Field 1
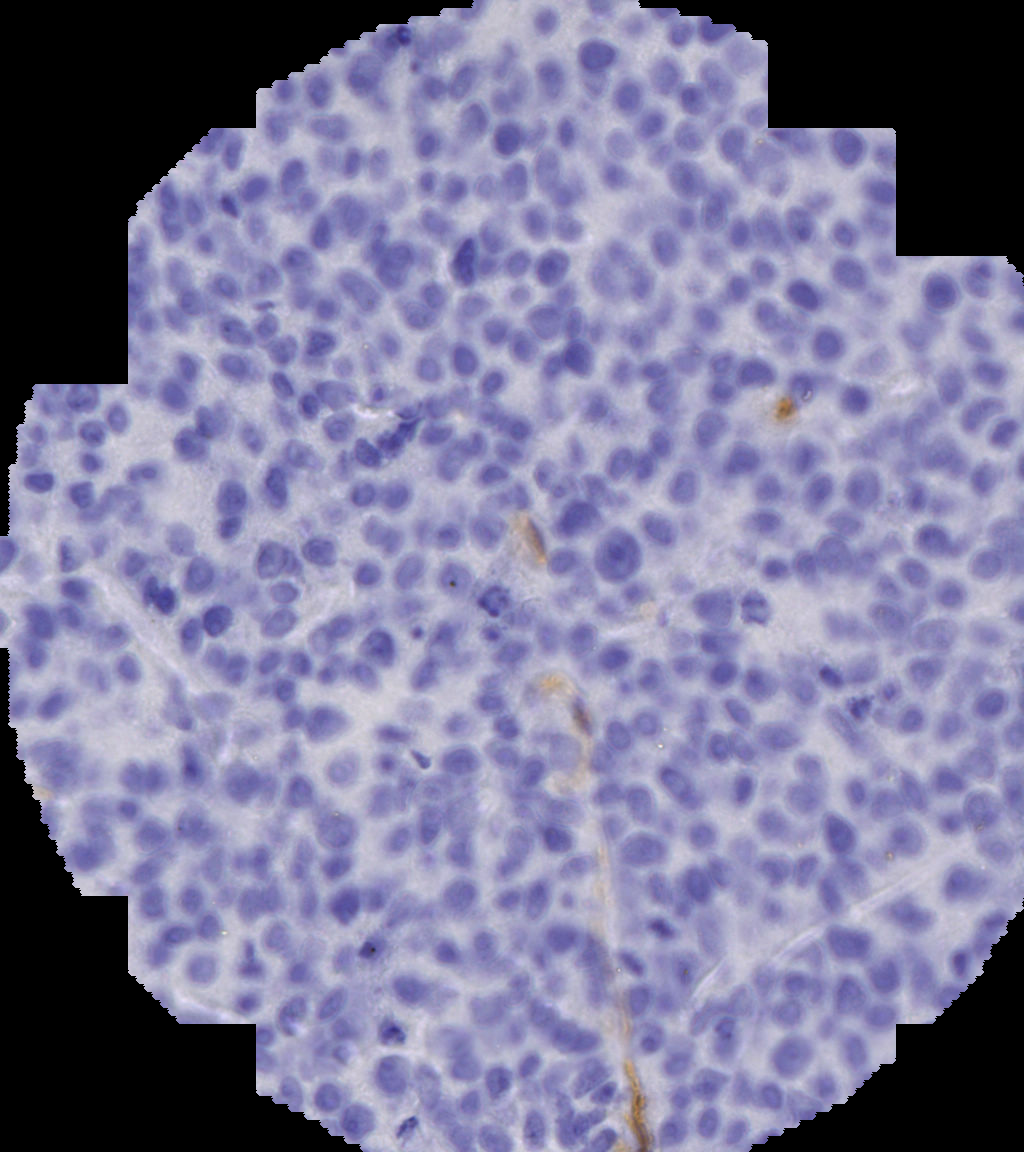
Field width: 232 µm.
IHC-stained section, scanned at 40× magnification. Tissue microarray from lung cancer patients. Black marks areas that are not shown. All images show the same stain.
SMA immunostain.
This field shows tumor.
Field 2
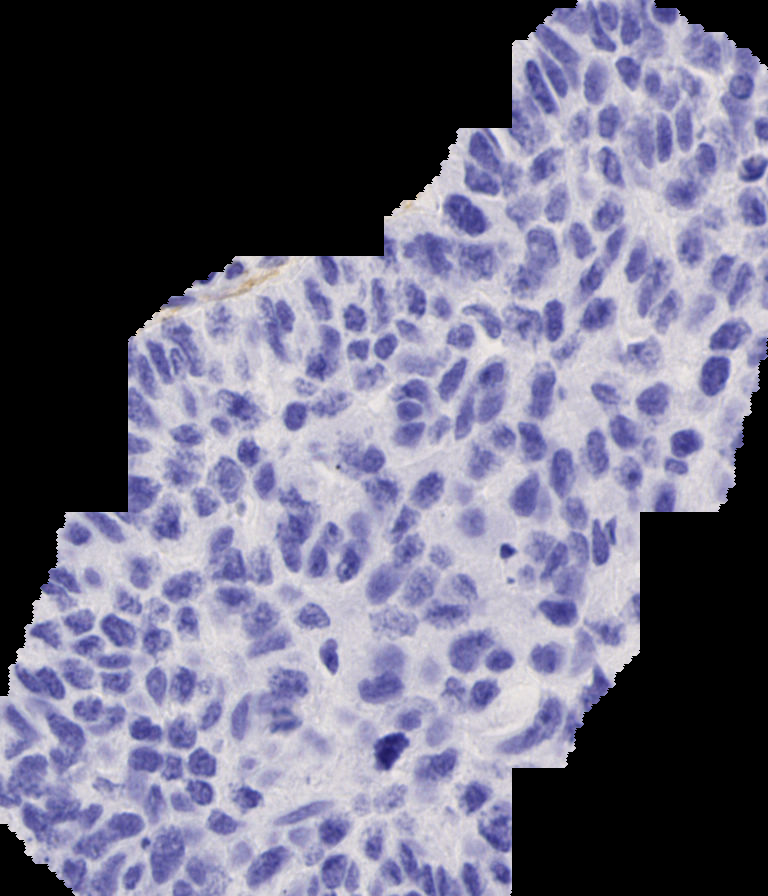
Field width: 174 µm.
Tissue type: tumor.
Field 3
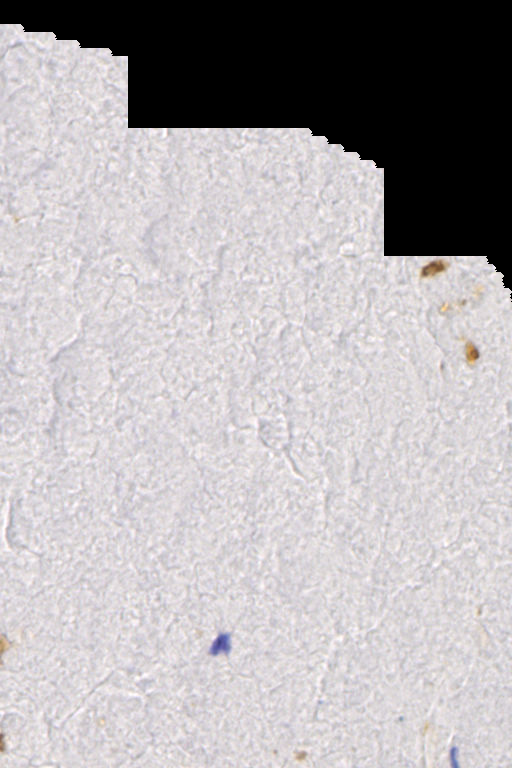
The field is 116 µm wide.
Necrotic tissue.